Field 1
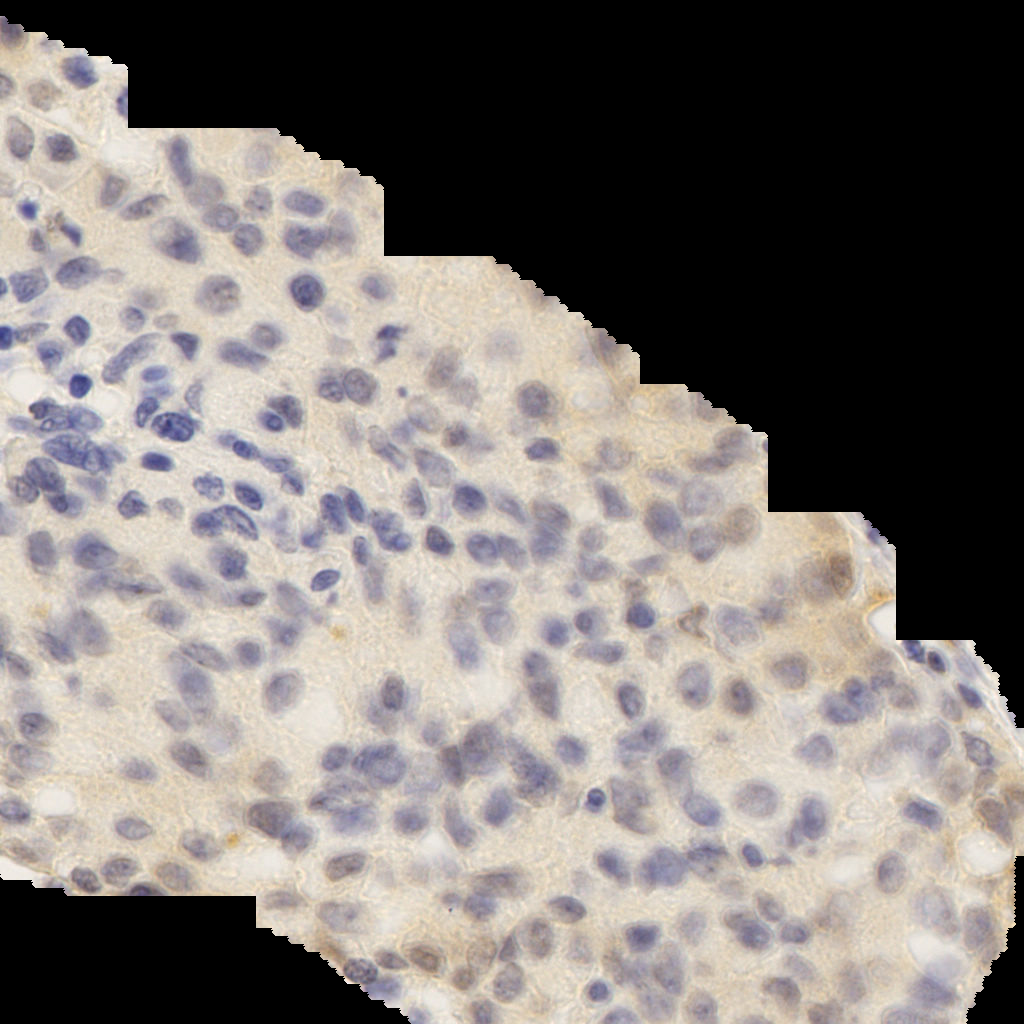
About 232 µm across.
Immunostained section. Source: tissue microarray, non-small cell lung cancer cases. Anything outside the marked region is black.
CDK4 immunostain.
This field shows tumor.
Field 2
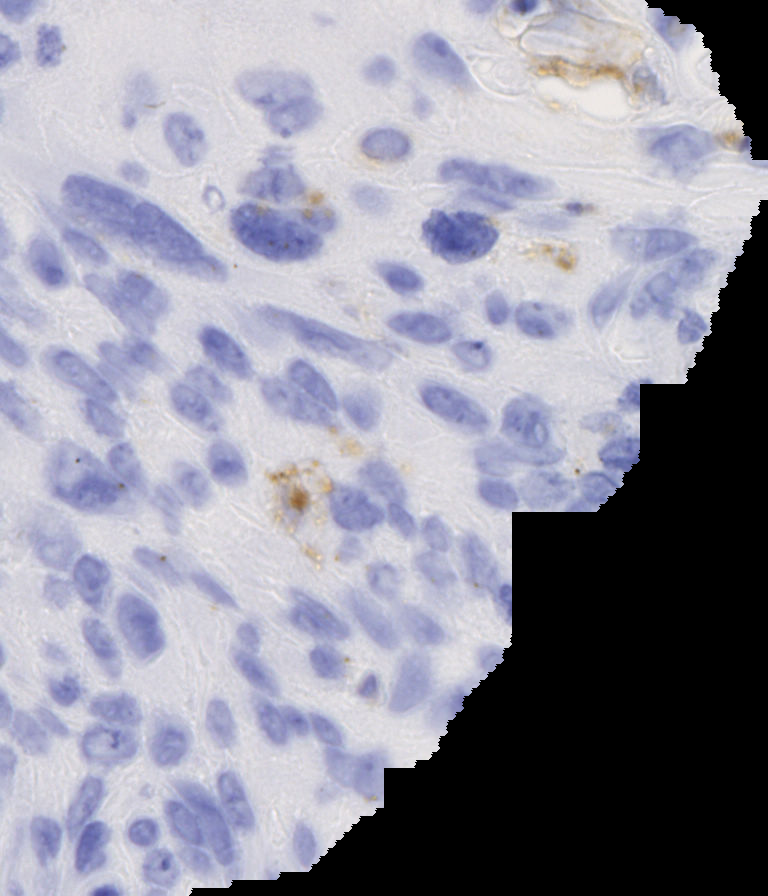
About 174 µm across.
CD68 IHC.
Tumor.
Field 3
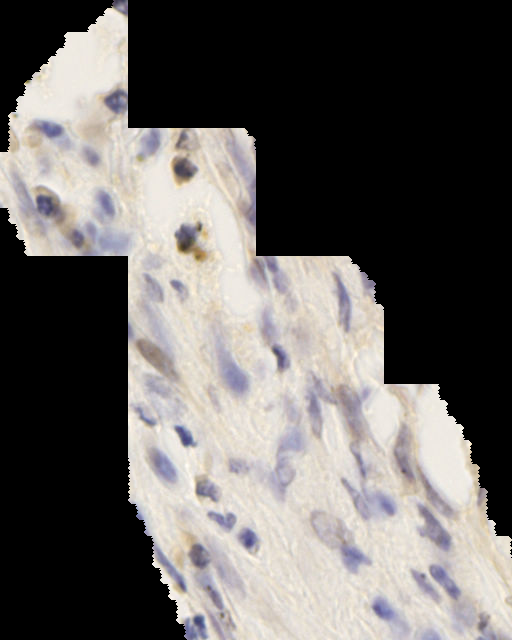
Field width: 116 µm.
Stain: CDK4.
This field shows stromal tissue.